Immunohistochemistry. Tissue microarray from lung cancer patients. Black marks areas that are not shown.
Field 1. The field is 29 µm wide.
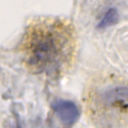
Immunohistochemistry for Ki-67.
The field consists mainly of alveoli.
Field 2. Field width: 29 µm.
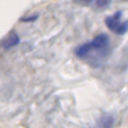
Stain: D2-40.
Tissue type: alveoli.
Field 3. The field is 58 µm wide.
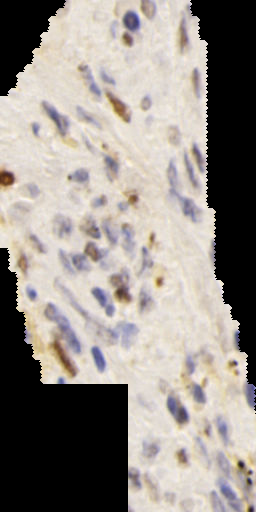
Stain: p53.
This field shows stroma.
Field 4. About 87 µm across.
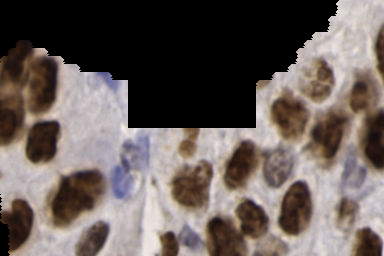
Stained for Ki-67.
Tumor.